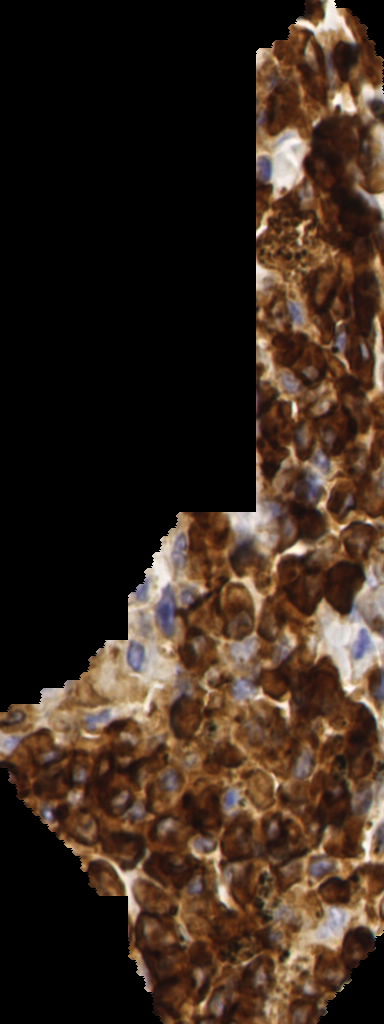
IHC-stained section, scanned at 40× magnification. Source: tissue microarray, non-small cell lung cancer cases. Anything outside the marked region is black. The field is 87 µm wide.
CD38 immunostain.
Tissue type: immune cells.